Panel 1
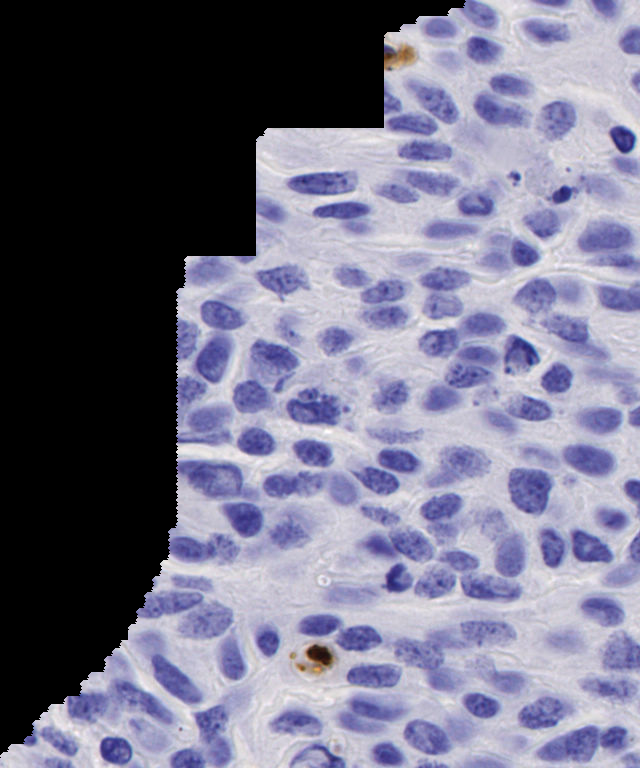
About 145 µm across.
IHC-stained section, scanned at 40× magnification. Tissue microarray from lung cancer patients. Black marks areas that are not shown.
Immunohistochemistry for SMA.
Tumor tissue.
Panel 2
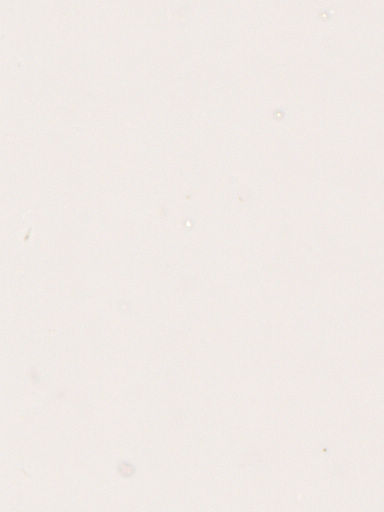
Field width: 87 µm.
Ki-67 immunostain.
Tissue type: background.
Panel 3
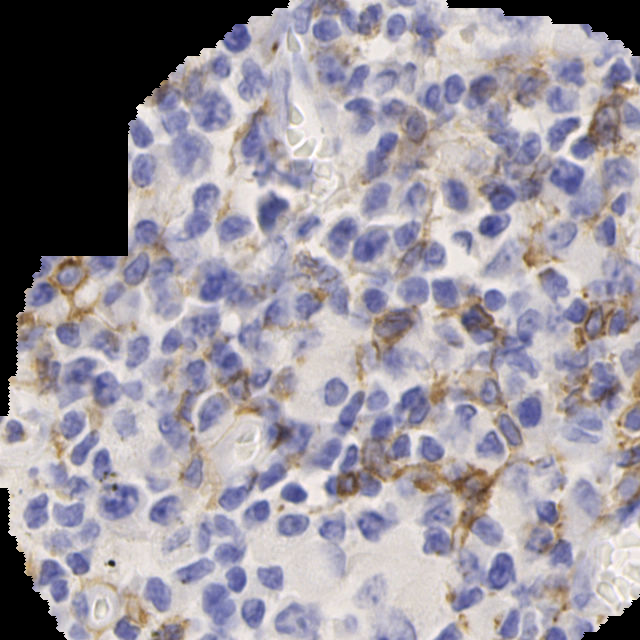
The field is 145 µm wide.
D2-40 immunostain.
This field shows immune cells.
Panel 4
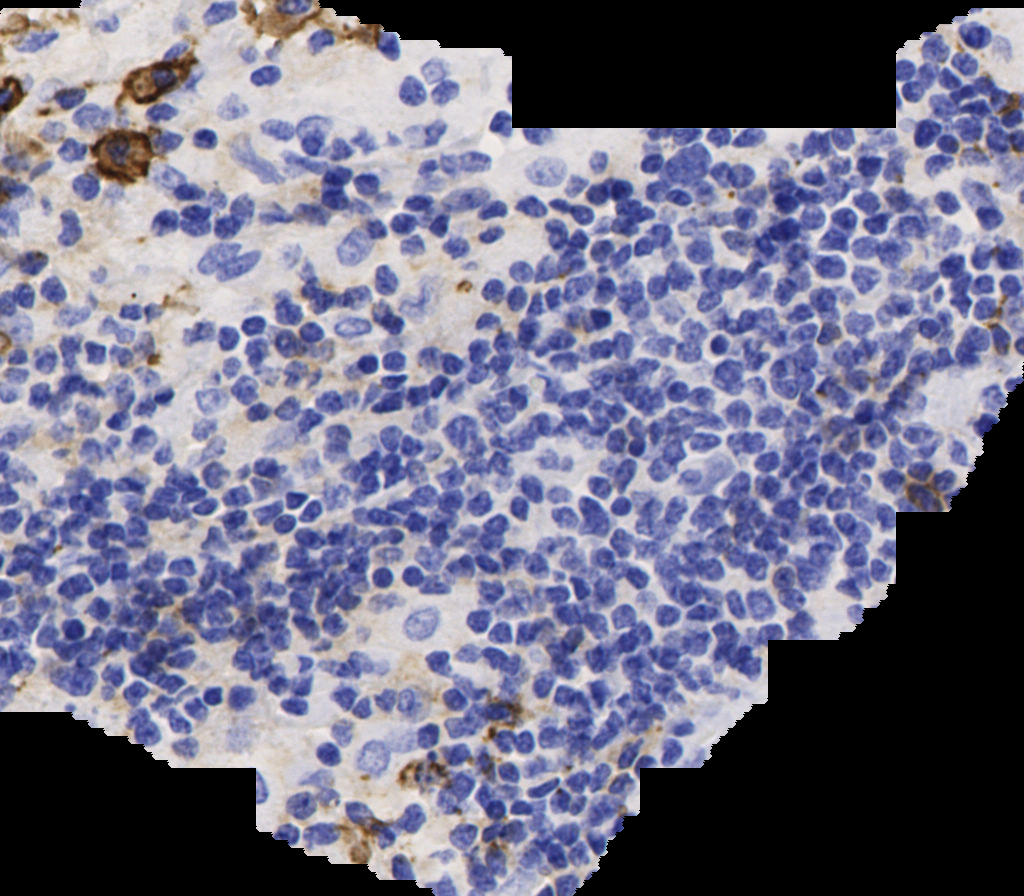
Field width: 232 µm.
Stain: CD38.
Predominantly immune cells.